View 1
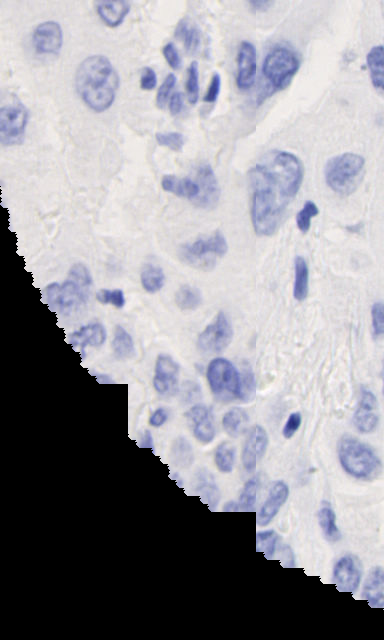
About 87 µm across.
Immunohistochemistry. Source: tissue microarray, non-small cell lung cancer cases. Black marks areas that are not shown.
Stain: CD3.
Tumor cells.
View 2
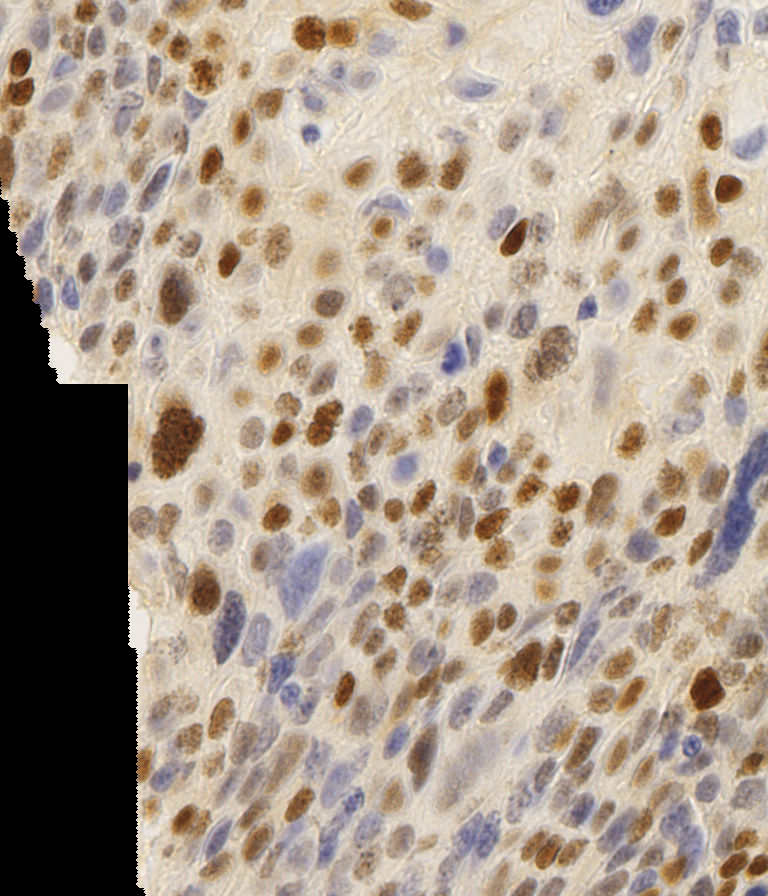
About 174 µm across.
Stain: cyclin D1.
Predominantly tumor cells.
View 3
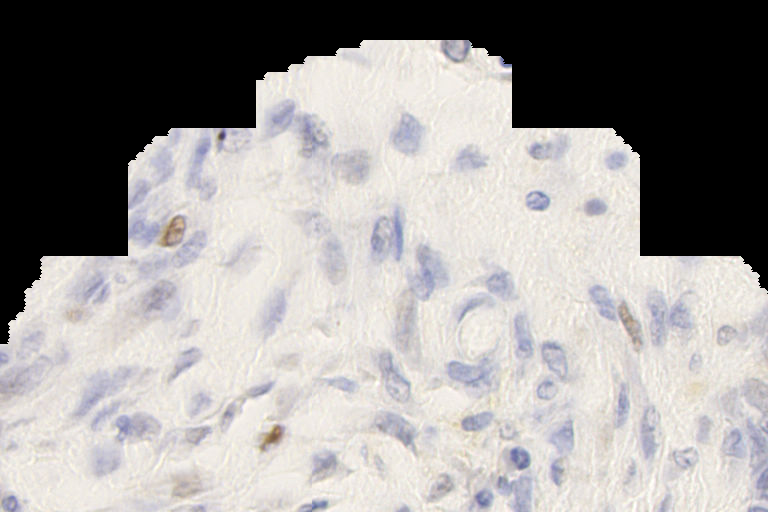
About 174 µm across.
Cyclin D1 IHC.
Predominantly stroma.
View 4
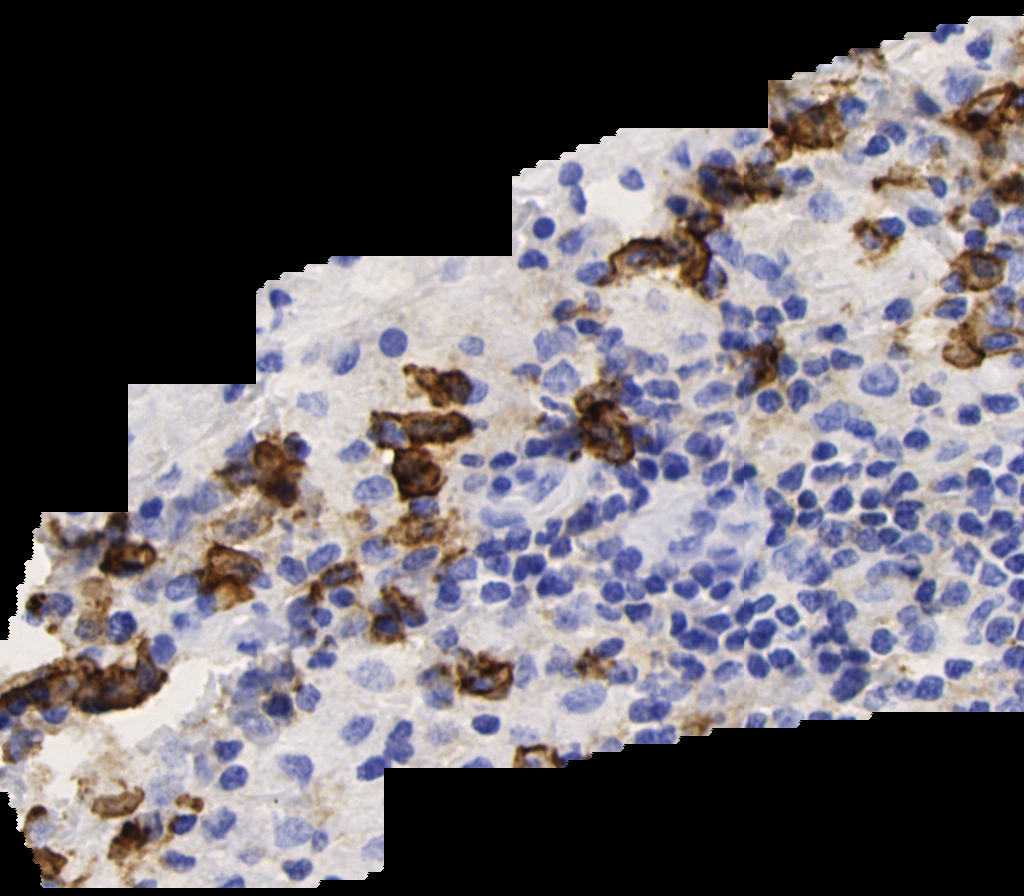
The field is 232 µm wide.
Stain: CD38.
Immune cells.